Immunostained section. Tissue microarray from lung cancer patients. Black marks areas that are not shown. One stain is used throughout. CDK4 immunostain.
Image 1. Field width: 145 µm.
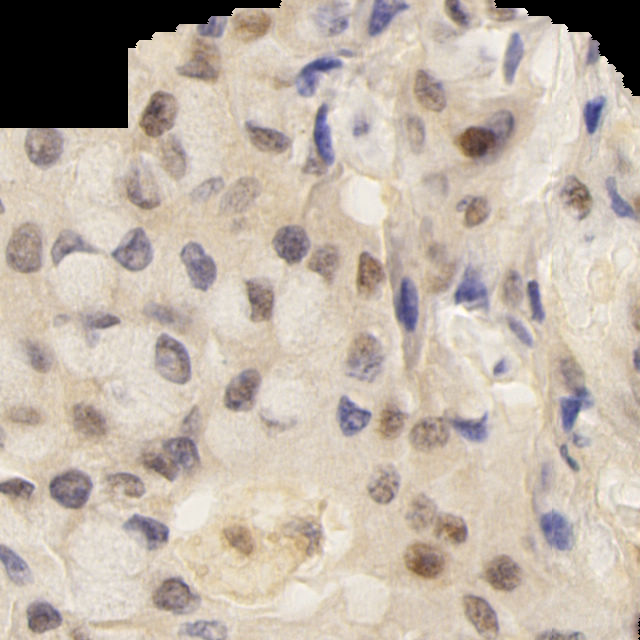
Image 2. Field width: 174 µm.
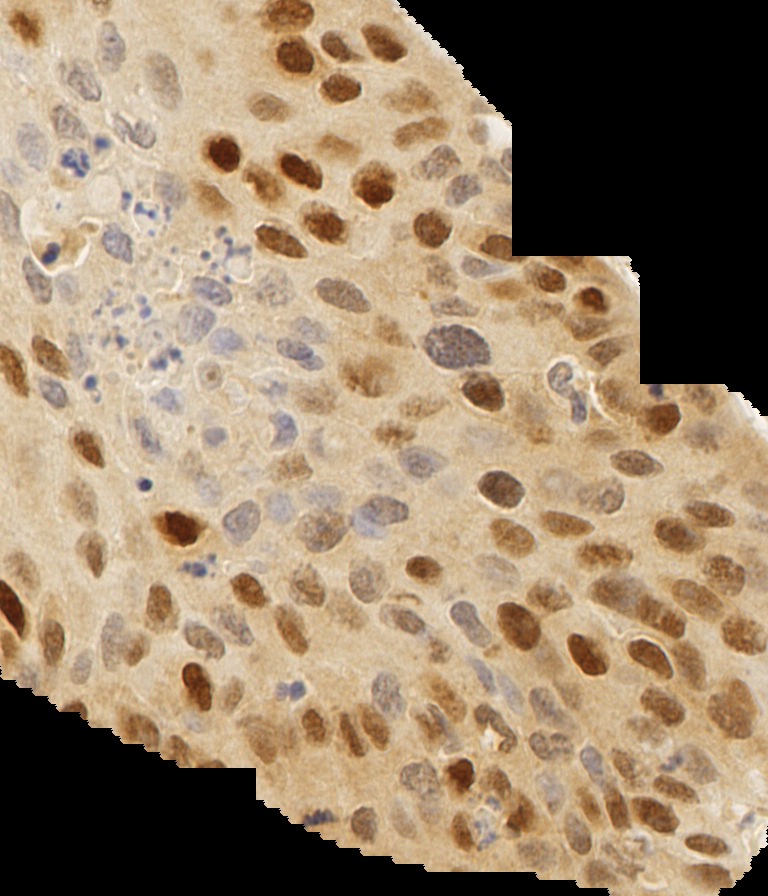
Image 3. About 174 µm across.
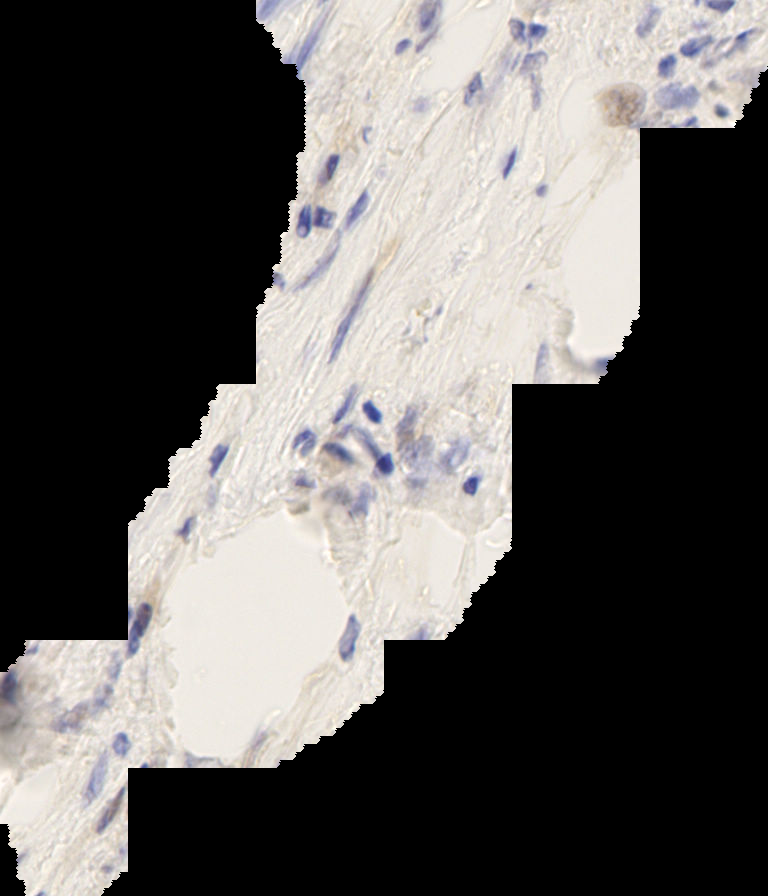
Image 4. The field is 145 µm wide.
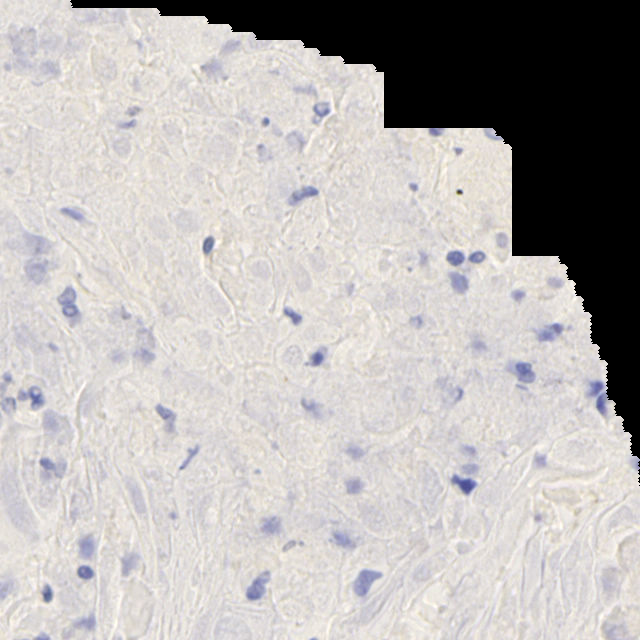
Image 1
Tumor tissue.
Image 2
Predominantly tumor tissue.
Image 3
Tissue type: stroma.
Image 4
This field shows necrotic tissue.